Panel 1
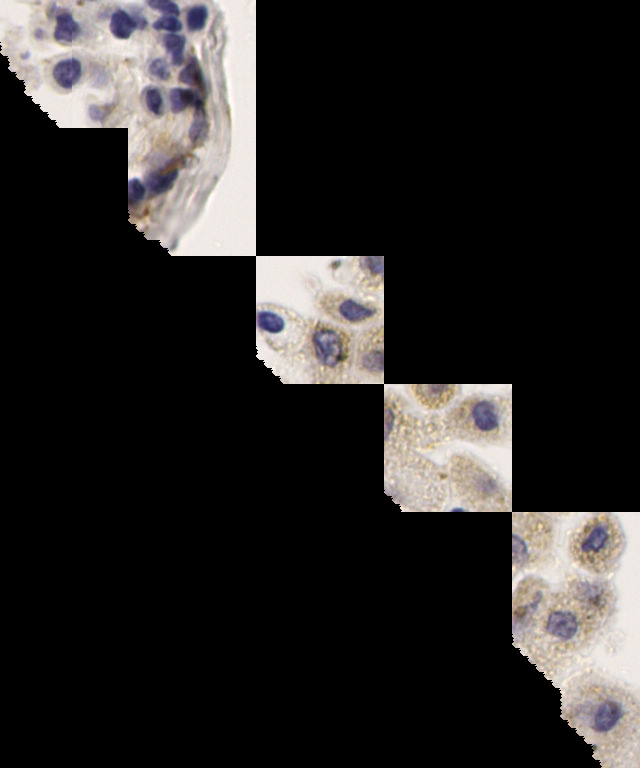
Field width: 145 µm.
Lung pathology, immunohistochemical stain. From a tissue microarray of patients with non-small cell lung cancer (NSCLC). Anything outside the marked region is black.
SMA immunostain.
The region was marked as alveoli.
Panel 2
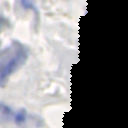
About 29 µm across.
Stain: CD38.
This field shows alveoli.
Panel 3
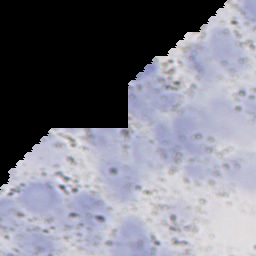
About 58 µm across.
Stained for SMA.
Tissue type: tumor cells.